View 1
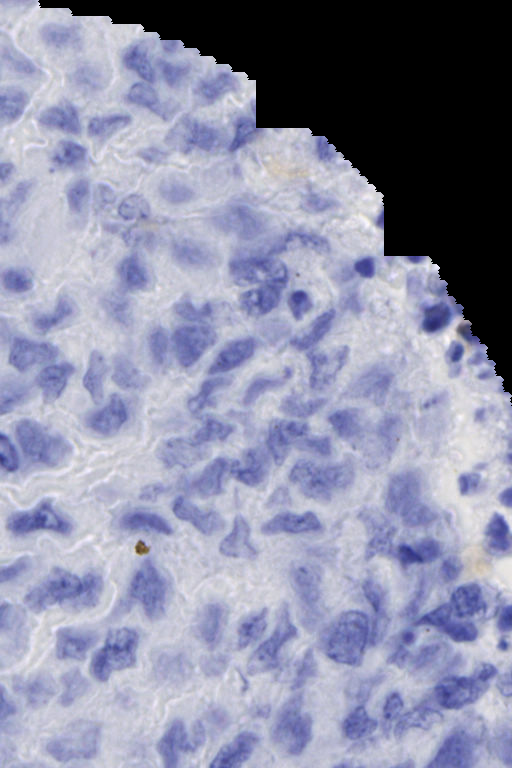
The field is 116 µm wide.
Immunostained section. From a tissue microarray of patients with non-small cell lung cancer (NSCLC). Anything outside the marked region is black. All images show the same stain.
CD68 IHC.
This field shows tumor cells.
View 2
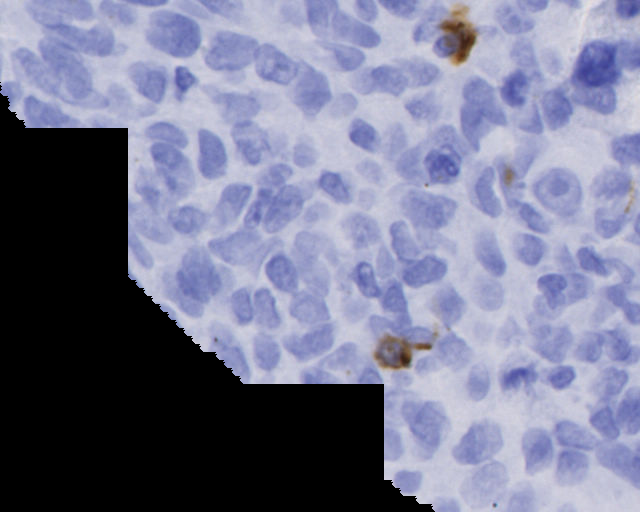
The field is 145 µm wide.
Tumor cells.
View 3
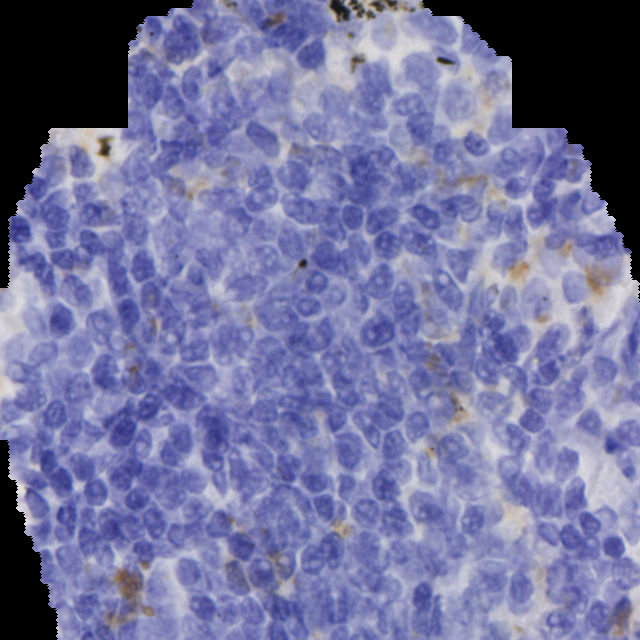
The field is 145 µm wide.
The region was marked as immune cells.